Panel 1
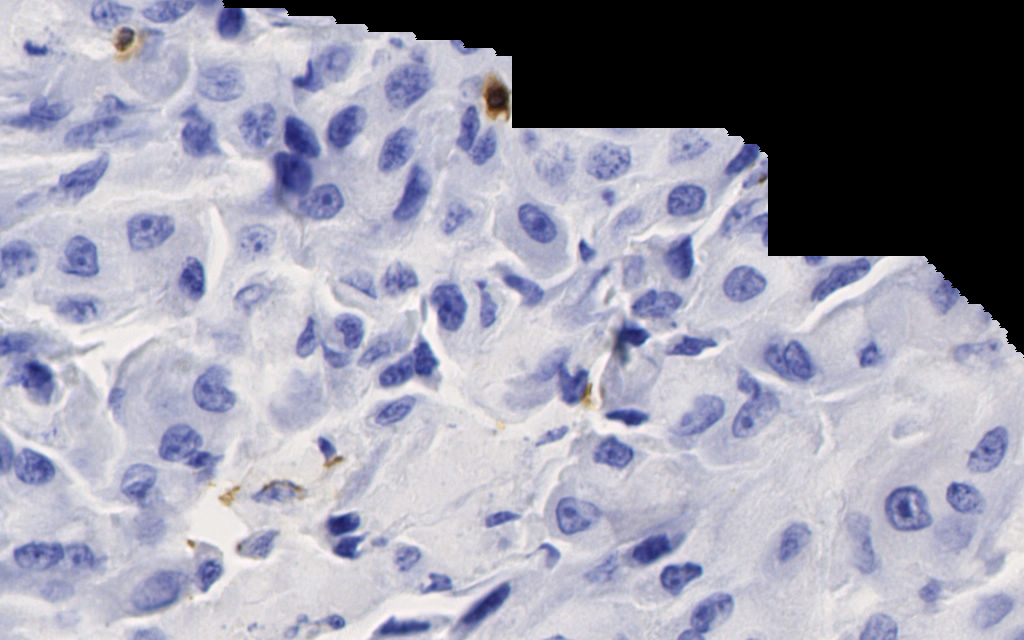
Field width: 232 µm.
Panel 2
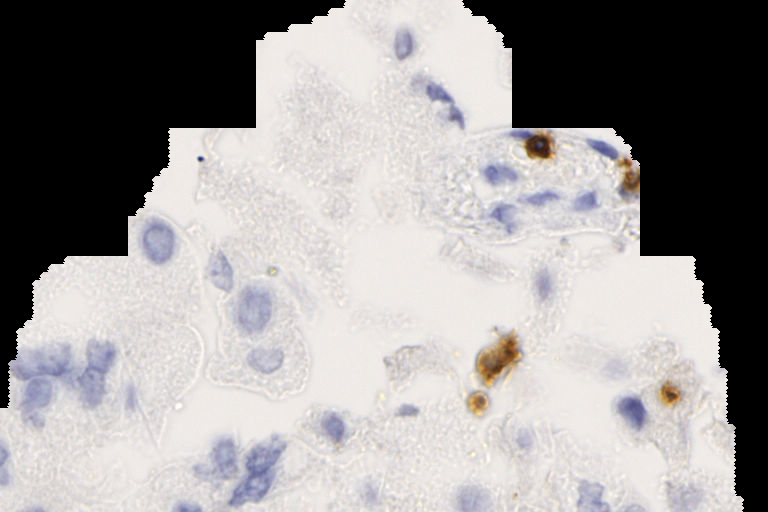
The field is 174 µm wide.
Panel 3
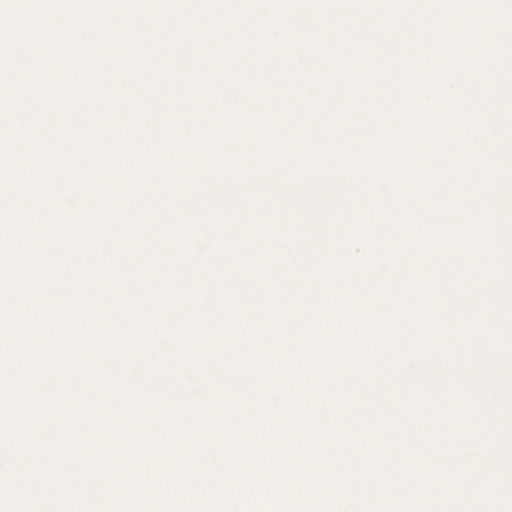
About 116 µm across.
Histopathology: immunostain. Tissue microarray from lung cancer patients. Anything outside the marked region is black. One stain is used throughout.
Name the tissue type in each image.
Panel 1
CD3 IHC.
Tumor tissue.
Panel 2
Tumor tissue.
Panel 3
Background.